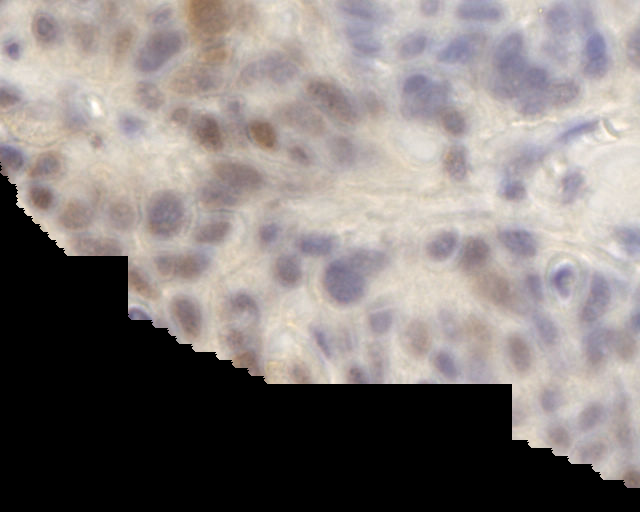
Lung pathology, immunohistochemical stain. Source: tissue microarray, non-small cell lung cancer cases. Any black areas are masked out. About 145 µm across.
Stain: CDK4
Tissue: tumor